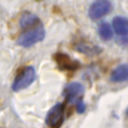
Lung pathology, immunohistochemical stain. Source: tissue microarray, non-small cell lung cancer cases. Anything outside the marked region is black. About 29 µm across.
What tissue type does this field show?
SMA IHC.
Alveoli.